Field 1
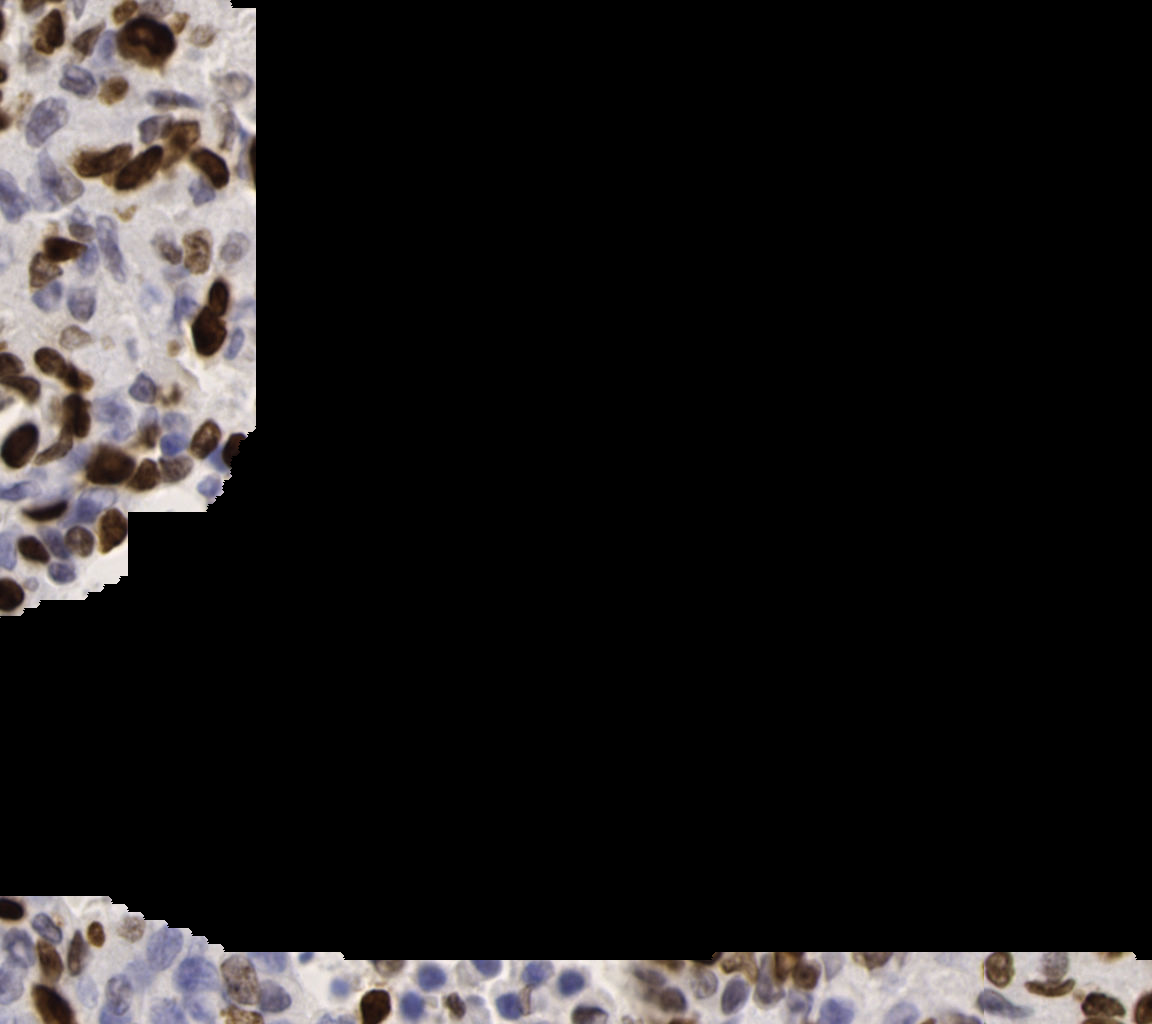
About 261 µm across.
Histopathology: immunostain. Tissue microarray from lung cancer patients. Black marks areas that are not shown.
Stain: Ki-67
Tissue: tumor
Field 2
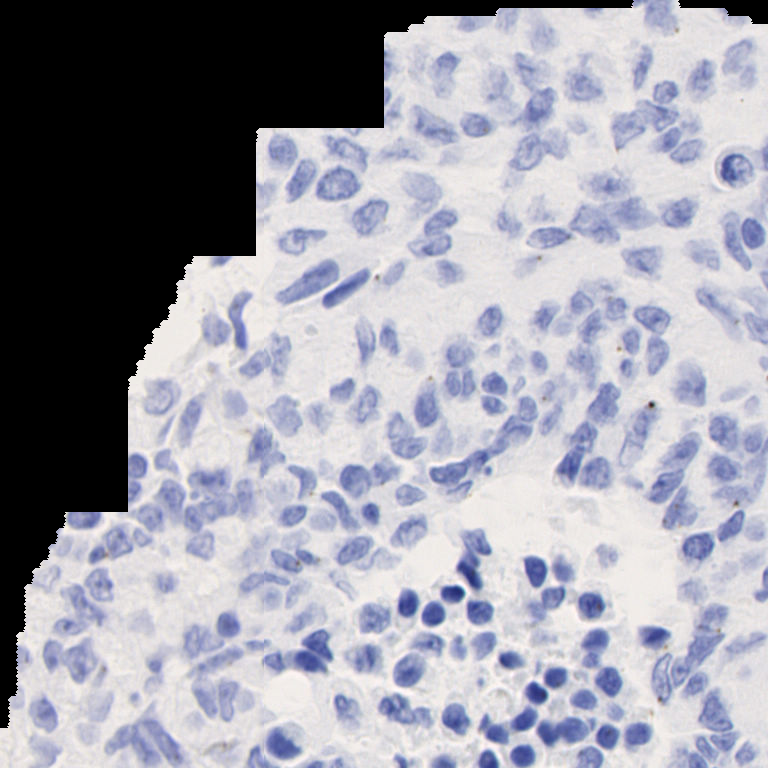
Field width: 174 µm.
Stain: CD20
Tissue: tumor